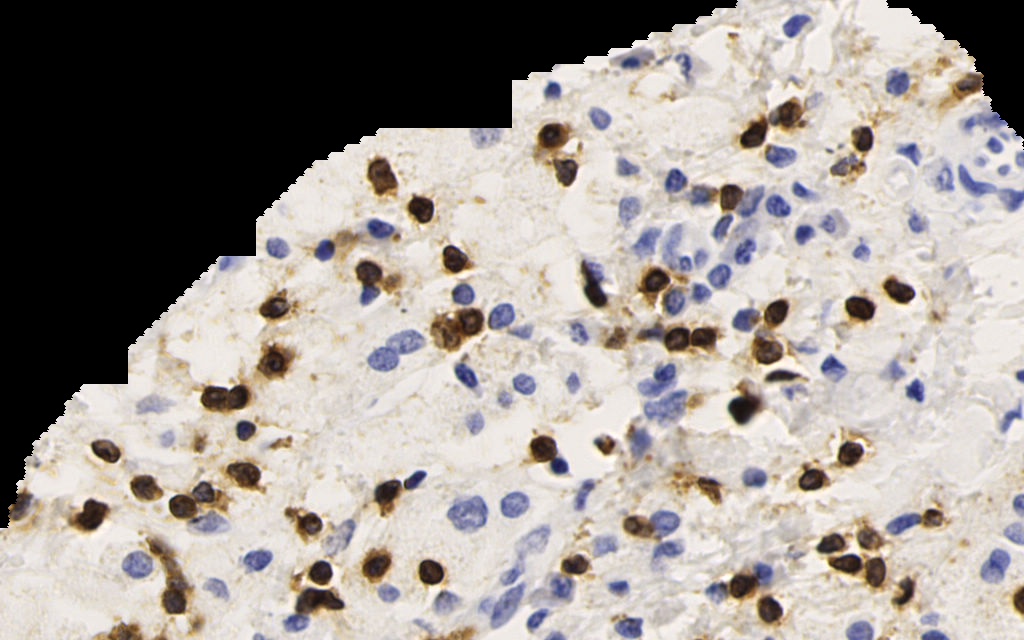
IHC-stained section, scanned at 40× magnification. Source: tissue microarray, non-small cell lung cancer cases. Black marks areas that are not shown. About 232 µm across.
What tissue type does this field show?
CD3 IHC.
Immune cells.